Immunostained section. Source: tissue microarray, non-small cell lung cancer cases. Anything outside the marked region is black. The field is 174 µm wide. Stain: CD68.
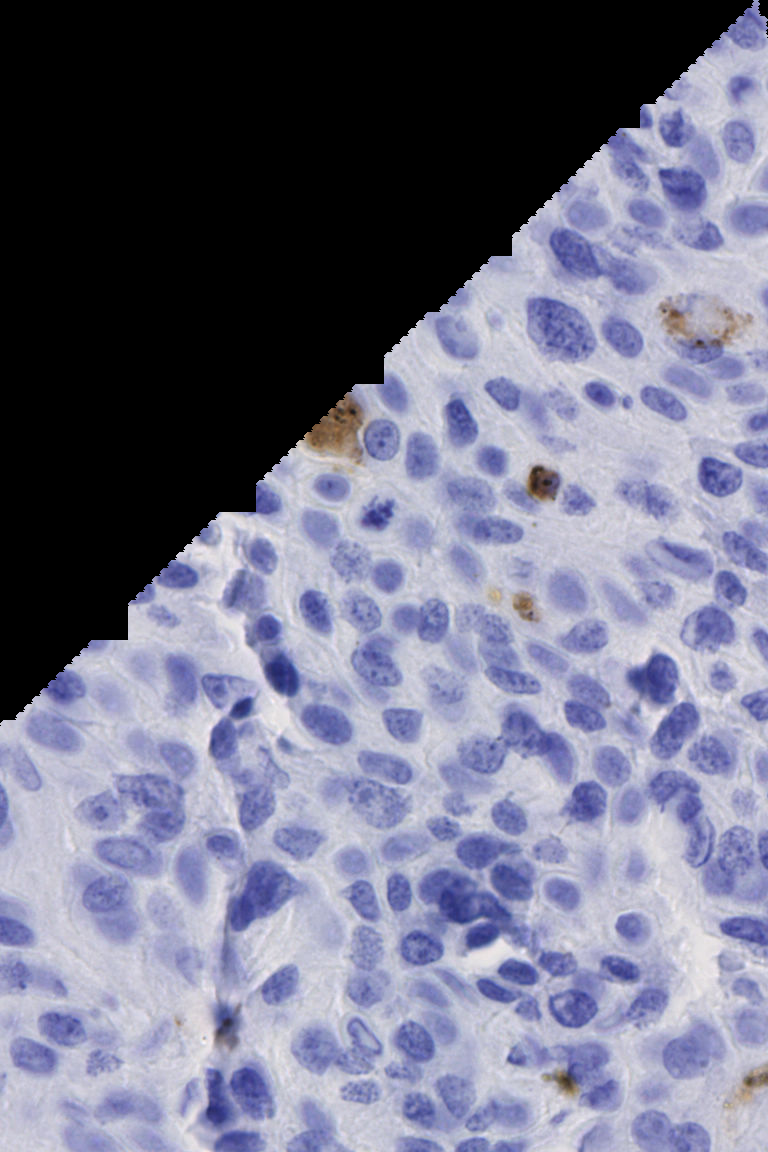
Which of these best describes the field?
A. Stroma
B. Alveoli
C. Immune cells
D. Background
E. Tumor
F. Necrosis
E. Tumor